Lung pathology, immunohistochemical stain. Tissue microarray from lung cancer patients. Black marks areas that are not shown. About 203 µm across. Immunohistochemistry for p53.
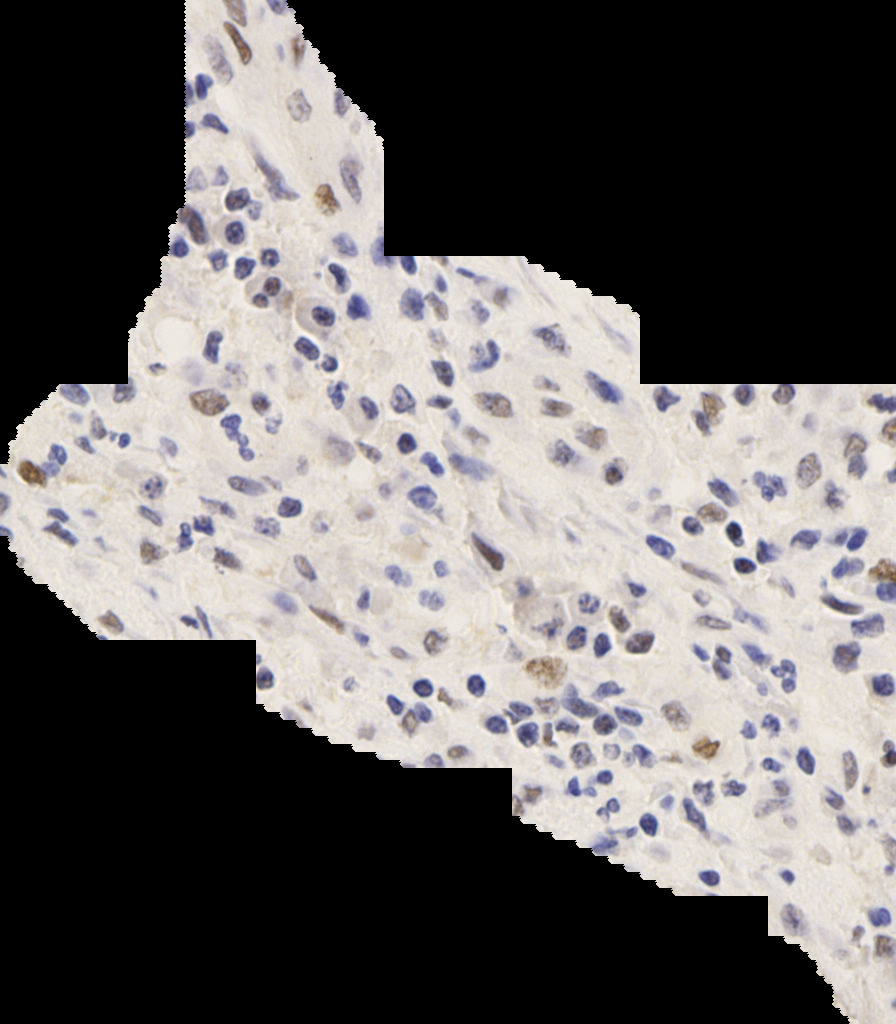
Predominantly stromal tissue.